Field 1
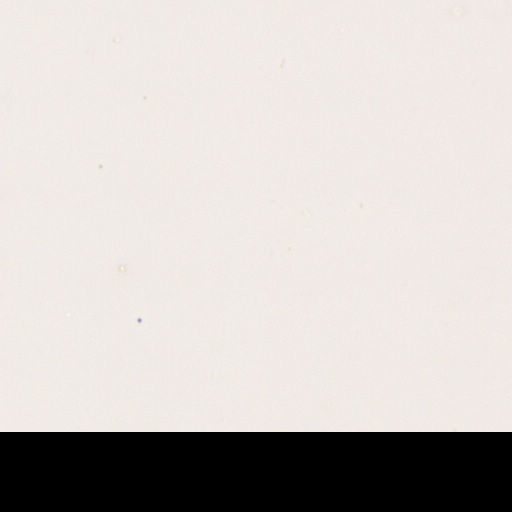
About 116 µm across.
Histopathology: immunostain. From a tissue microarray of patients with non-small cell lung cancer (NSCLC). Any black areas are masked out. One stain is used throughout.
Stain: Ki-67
Tissue: background
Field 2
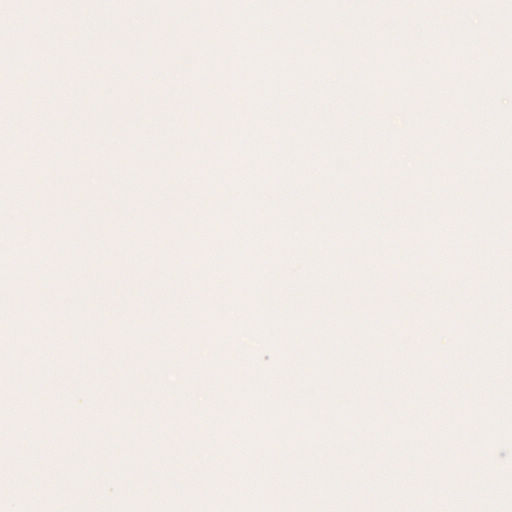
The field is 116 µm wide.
Tissue: background